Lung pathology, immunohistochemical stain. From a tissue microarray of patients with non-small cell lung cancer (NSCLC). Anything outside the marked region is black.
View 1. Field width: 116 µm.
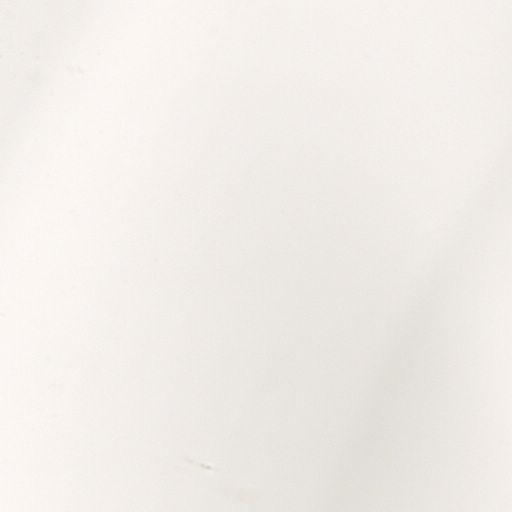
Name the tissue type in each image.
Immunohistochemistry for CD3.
Background.
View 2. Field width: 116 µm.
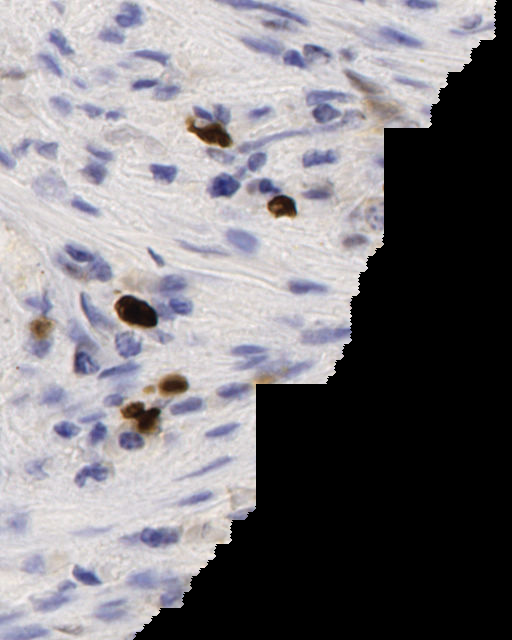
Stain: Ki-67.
Stromal tissue.
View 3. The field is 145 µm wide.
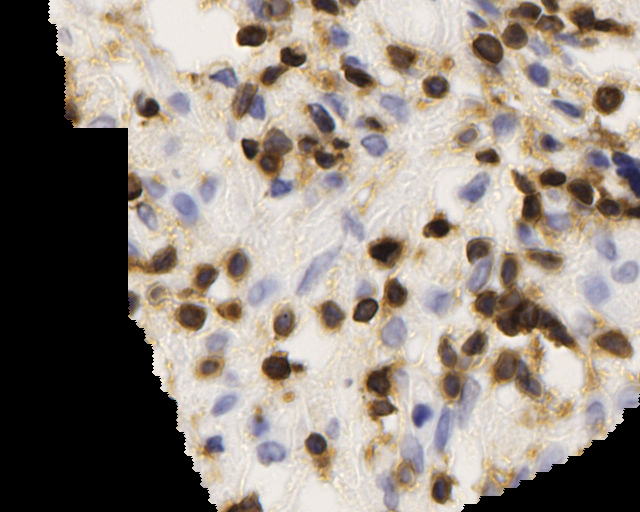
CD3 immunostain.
Immune cells.